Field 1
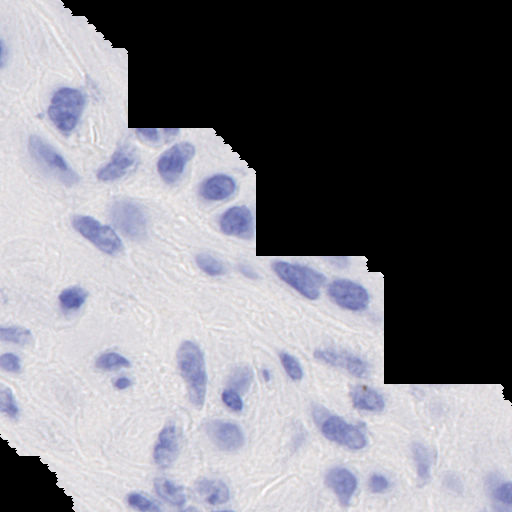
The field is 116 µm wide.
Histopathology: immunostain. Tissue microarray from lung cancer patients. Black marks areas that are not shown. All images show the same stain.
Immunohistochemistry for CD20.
The region was marked as tumor cells.
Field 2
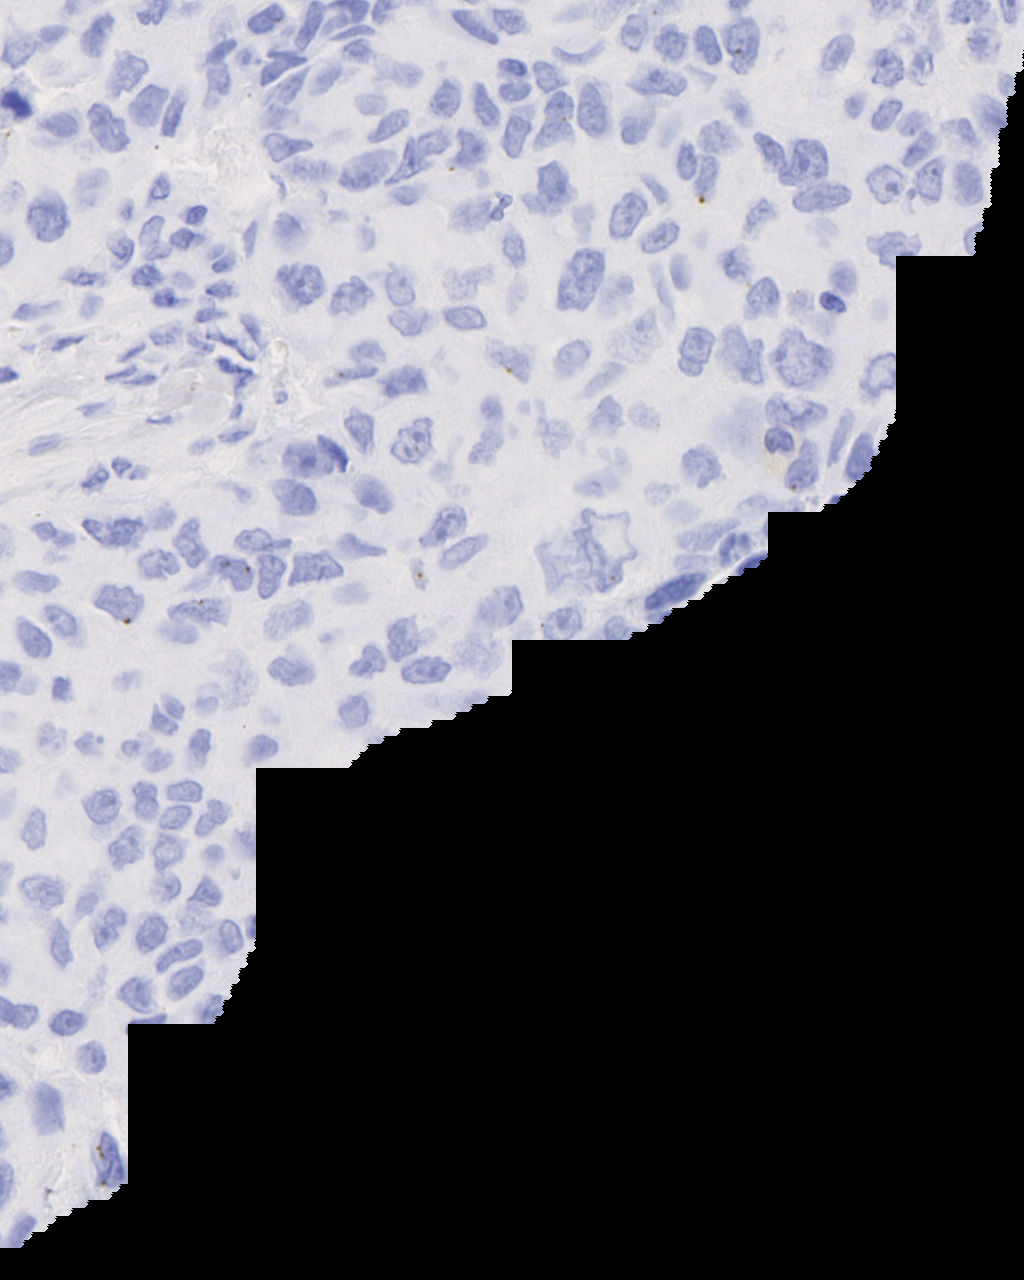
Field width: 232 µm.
Tumor cells.
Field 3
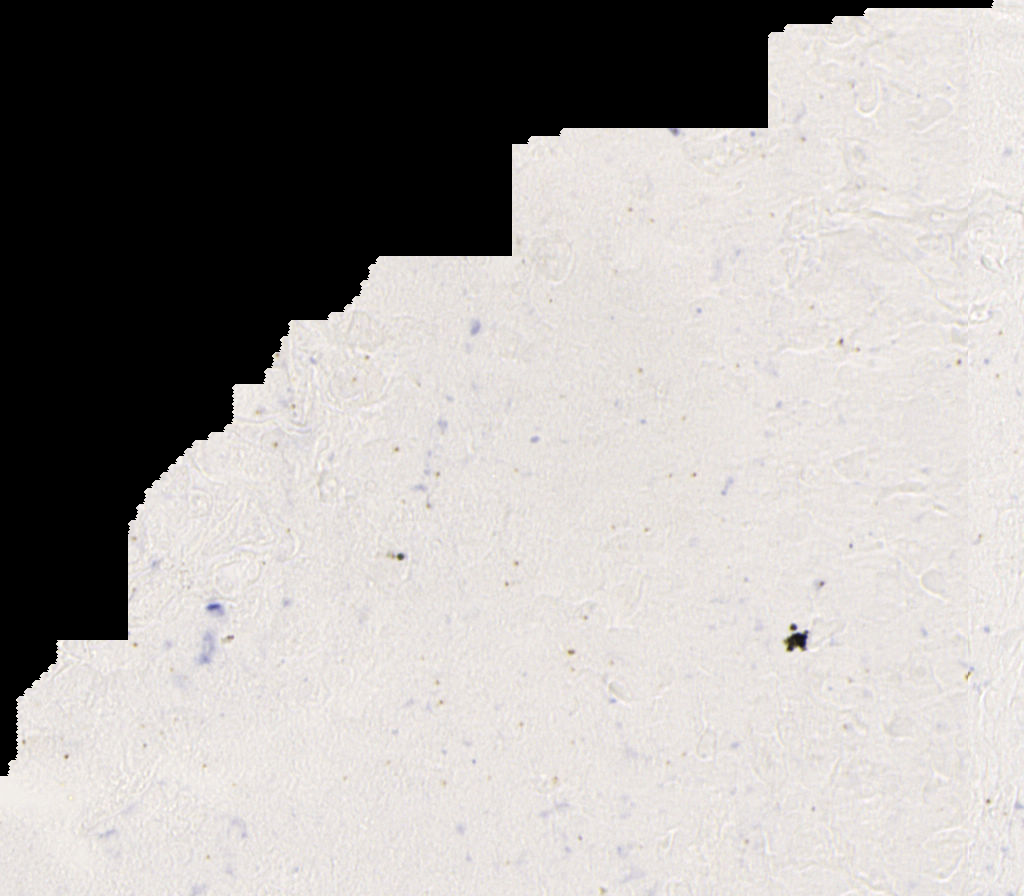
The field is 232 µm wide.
Necrotic tissue.